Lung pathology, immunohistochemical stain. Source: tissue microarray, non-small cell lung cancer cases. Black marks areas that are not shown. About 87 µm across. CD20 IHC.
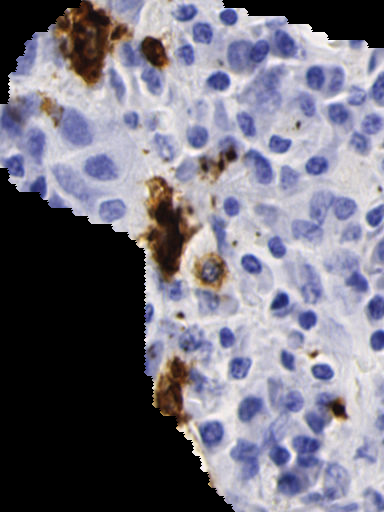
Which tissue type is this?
Immune cells.